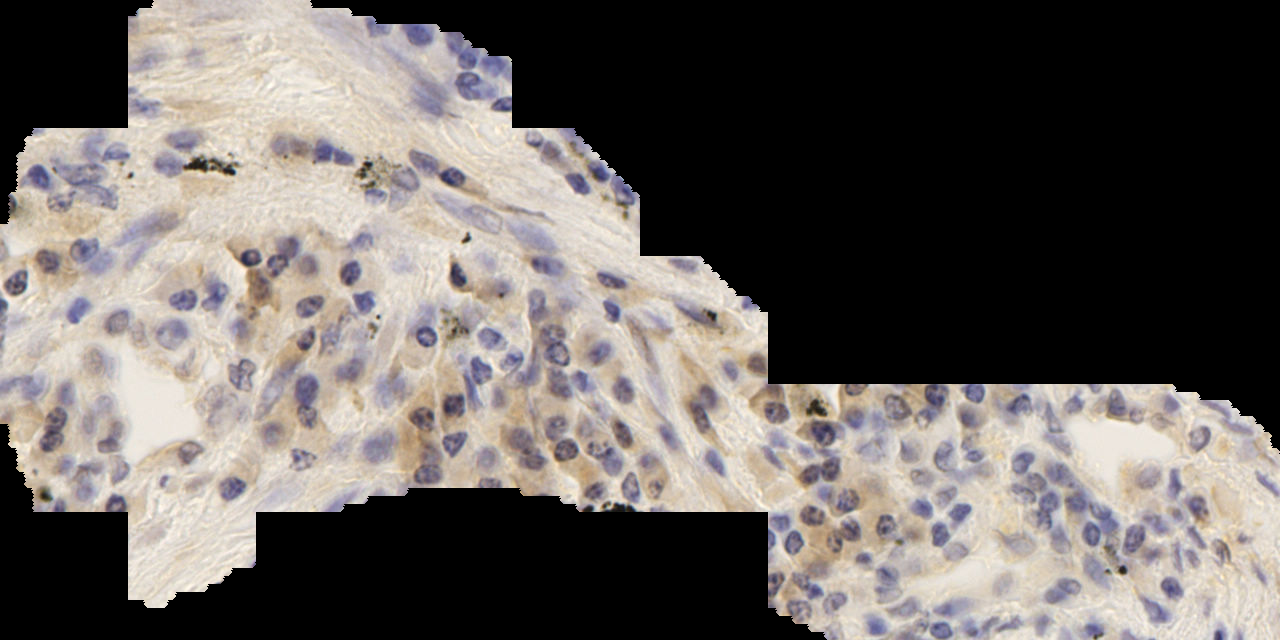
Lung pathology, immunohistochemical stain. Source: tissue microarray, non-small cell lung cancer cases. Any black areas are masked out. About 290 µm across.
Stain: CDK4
Tissue: stroma